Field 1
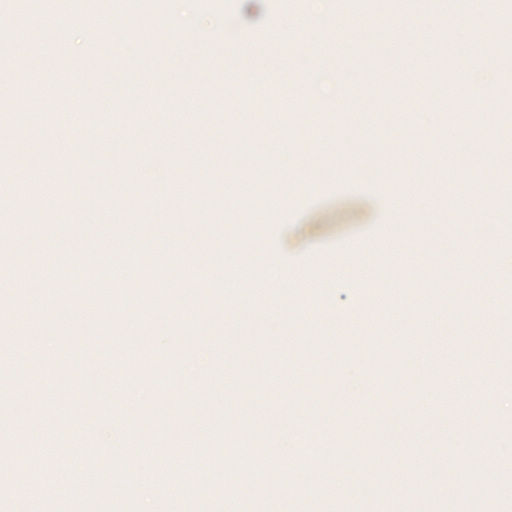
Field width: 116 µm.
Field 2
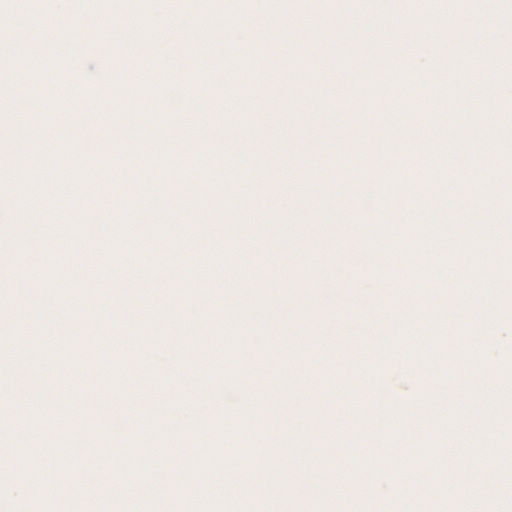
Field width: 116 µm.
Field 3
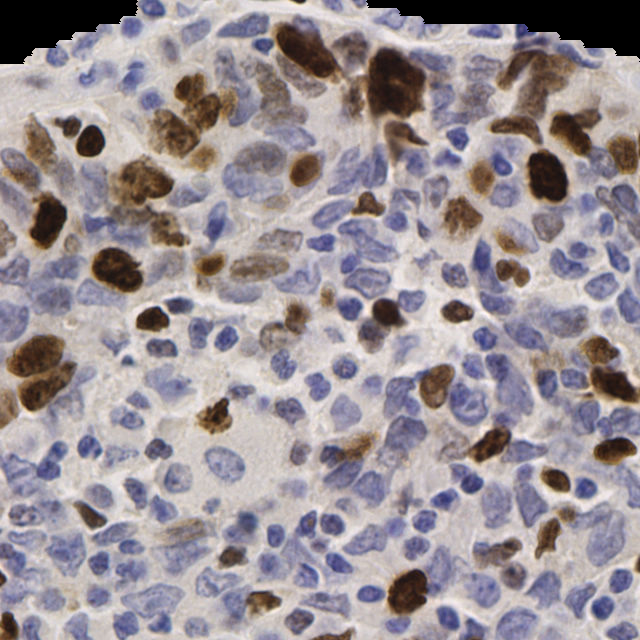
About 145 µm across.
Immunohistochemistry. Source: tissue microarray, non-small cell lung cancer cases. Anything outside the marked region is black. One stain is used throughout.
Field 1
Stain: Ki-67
Tissue: background
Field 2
Tissue: background
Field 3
Tissue: tumor